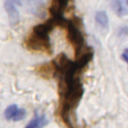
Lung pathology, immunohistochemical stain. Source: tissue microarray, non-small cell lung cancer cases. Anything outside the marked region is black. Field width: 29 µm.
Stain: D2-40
Tissue: alveoli